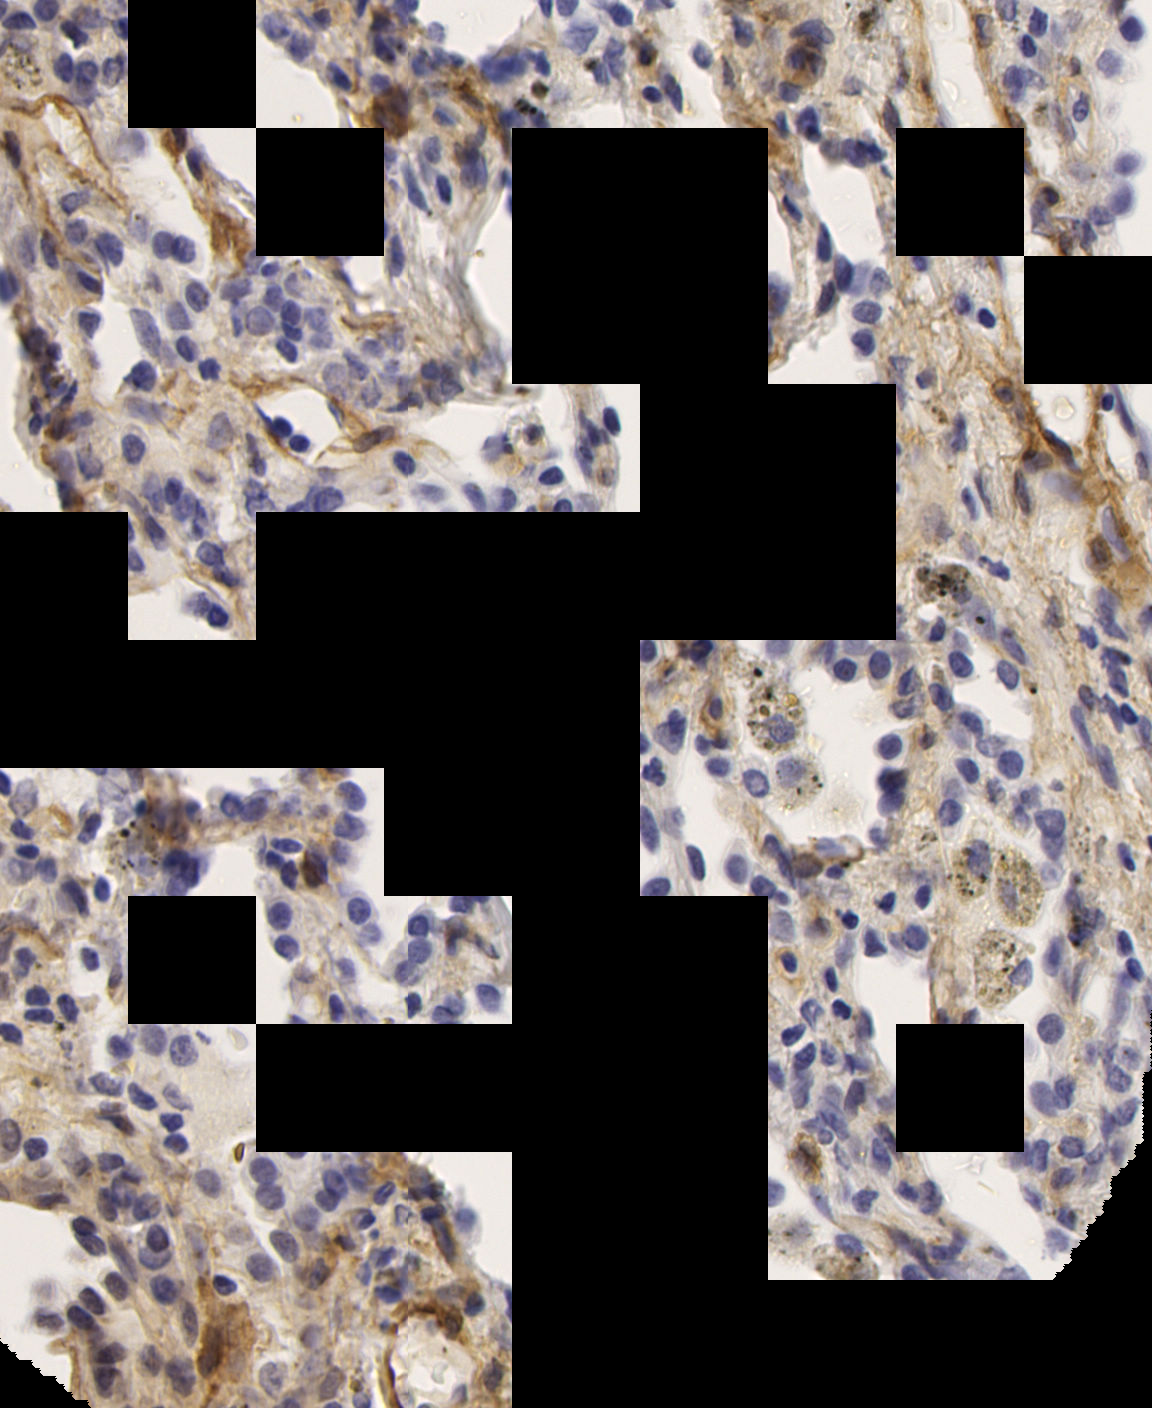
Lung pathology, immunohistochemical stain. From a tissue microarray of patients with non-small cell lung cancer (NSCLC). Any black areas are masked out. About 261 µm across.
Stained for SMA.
Tissue type: alveolar tissue.